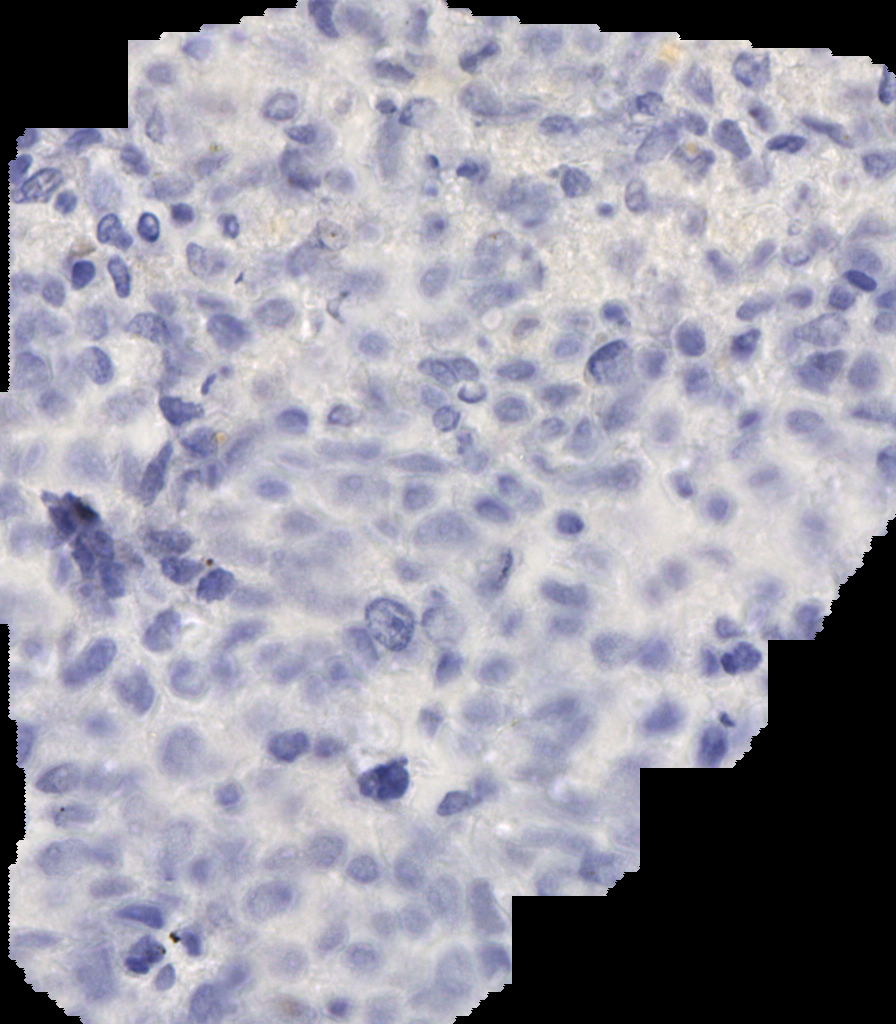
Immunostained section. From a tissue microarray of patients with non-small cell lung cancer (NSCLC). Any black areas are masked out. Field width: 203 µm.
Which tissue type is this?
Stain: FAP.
Tumor cells.